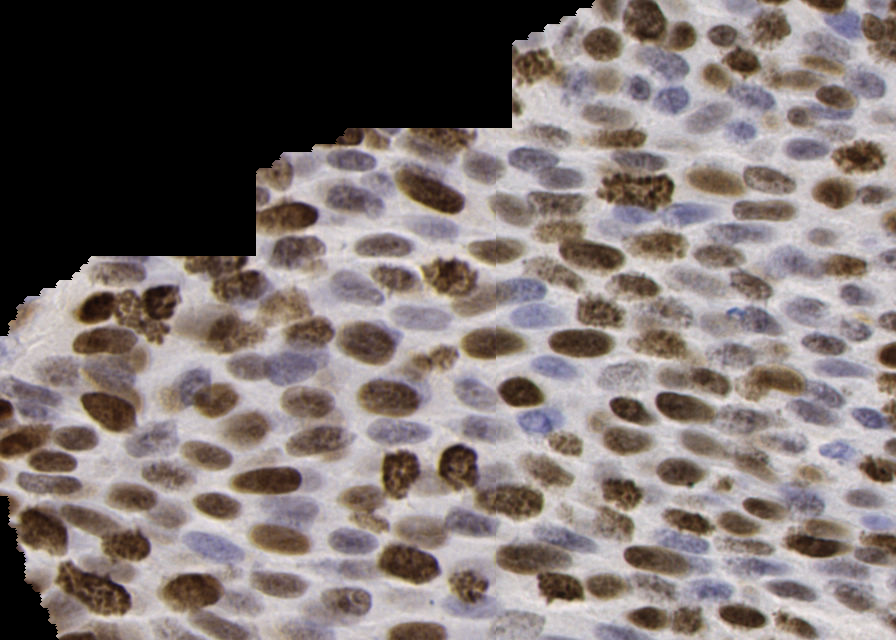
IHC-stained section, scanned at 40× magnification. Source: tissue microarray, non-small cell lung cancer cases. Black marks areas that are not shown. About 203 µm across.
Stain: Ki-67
Tissue: tumor